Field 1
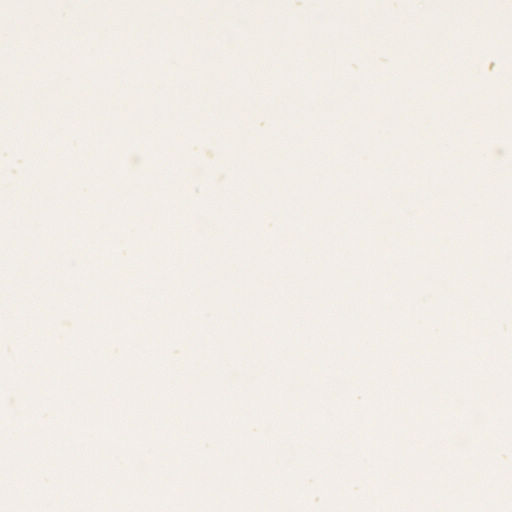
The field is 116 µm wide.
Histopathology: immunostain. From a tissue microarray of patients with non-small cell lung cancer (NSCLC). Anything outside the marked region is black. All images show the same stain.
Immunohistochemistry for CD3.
Background.
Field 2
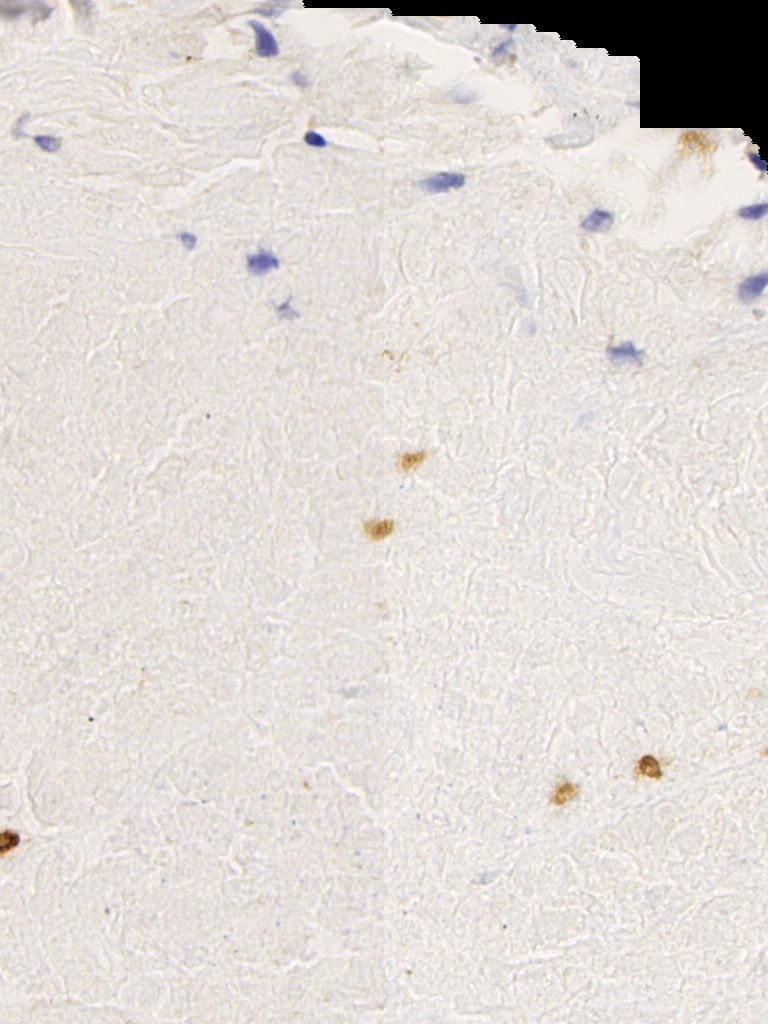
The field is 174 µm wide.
Tissue type: necrotic tissue.
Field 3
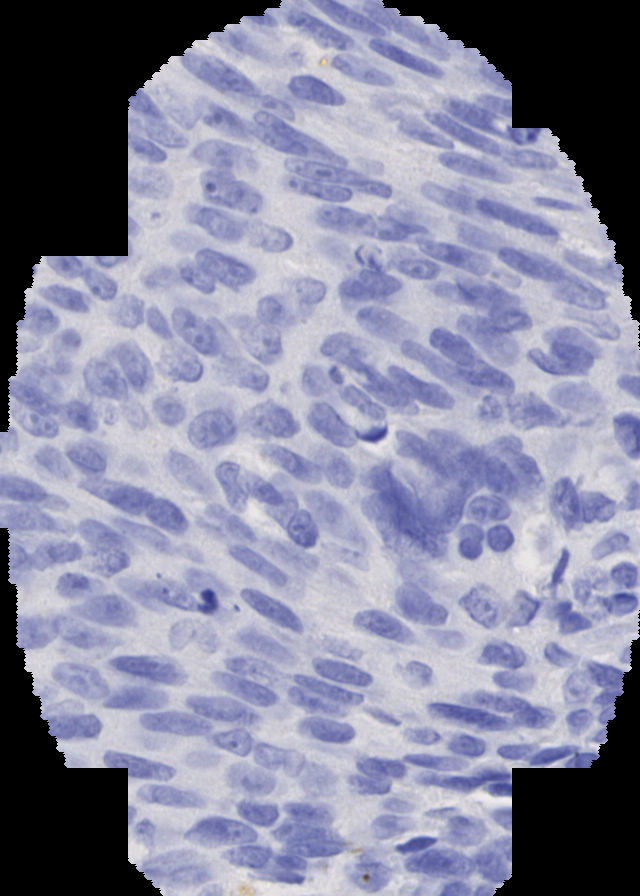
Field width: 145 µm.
The field consists mainly of tumor.